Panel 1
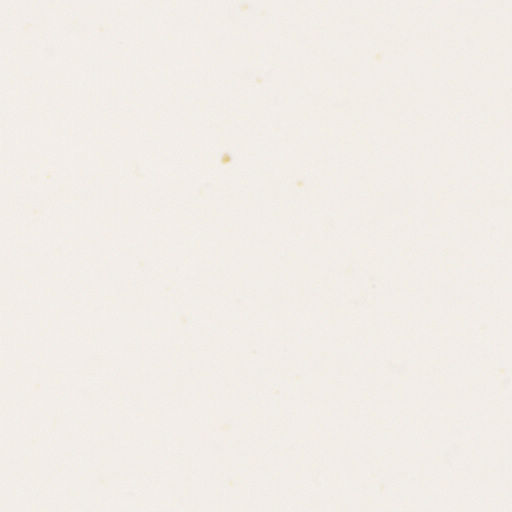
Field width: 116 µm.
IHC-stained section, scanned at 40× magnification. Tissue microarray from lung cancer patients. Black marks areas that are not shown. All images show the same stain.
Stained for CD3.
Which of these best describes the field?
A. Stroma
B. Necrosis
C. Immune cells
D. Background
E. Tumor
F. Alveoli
D. Background
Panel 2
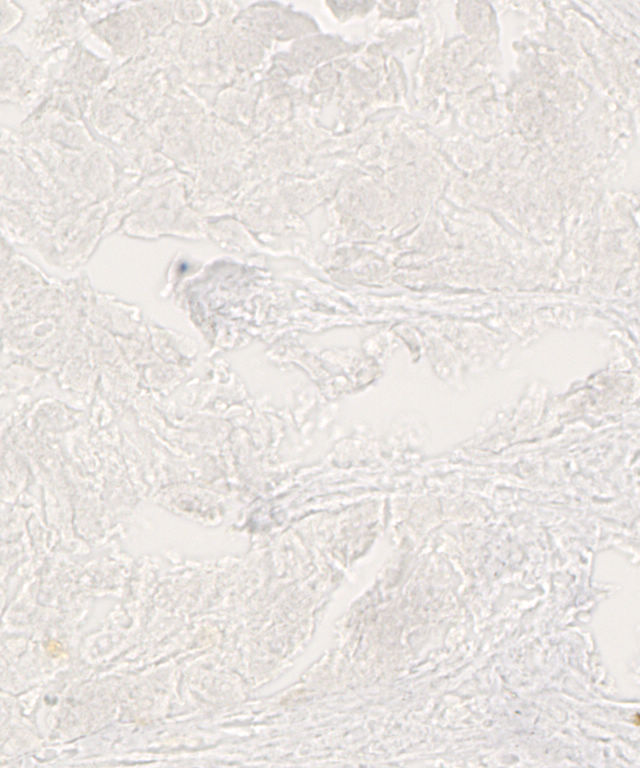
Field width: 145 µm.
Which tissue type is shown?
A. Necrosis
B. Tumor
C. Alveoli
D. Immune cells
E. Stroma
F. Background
A. Necrosis